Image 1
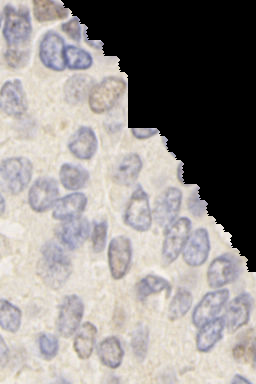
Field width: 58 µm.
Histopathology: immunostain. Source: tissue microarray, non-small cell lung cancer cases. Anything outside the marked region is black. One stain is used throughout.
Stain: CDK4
Tissue: tumor
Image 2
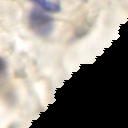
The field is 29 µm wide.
Tissue: alveoli
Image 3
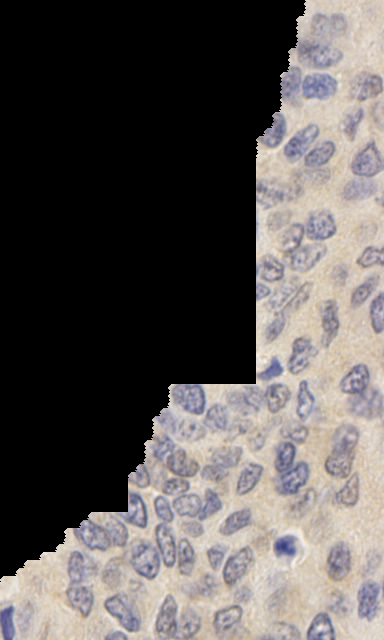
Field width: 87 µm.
Tissue: tumor